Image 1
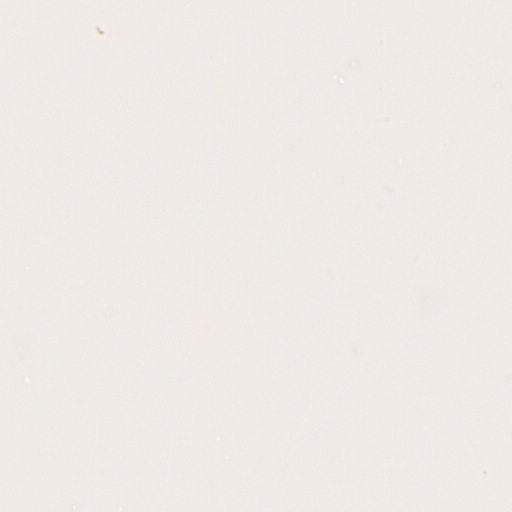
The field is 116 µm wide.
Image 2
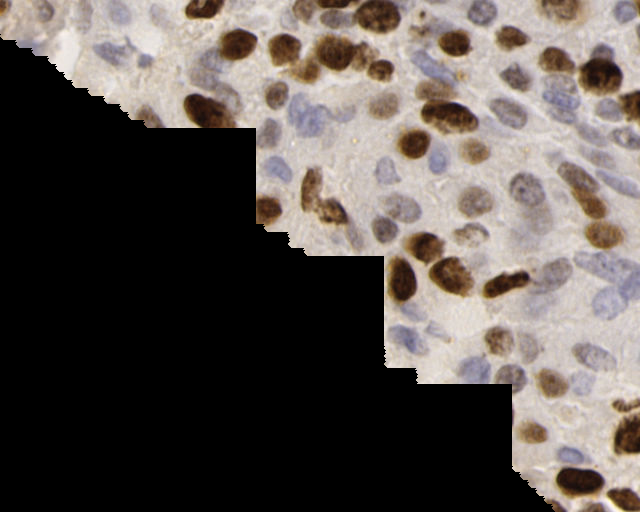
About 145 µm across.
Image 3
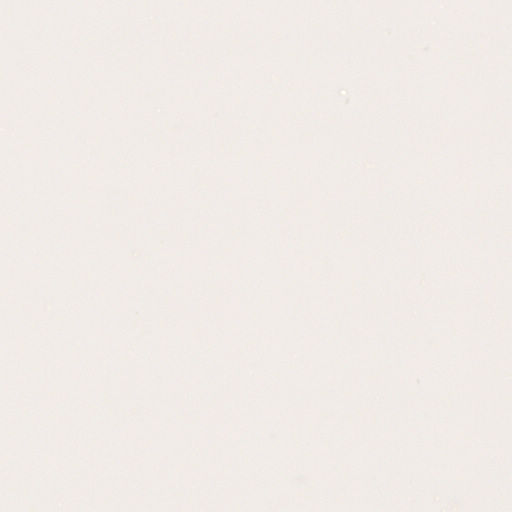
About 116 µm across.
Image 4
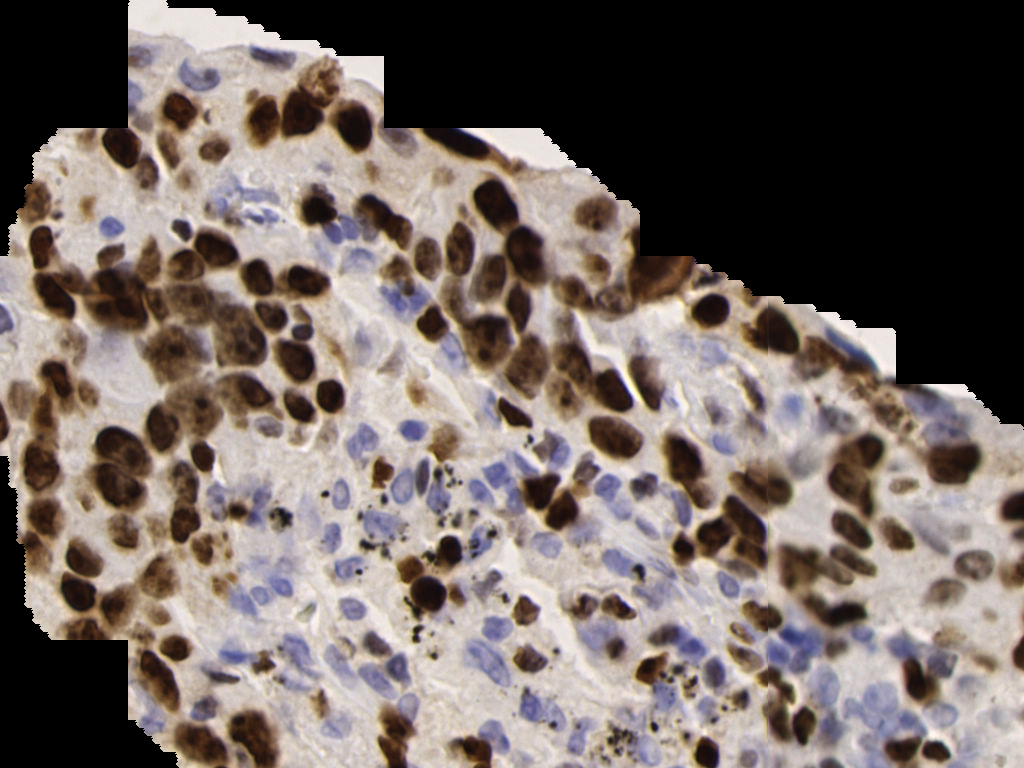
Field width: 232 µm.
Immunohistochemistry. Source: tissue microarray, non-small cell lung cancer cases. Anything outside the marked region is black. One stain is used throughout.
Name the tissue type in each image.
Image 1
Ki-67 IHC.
Background.
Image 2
Tumor cells.
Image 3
Background.
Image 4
Tumor cells.